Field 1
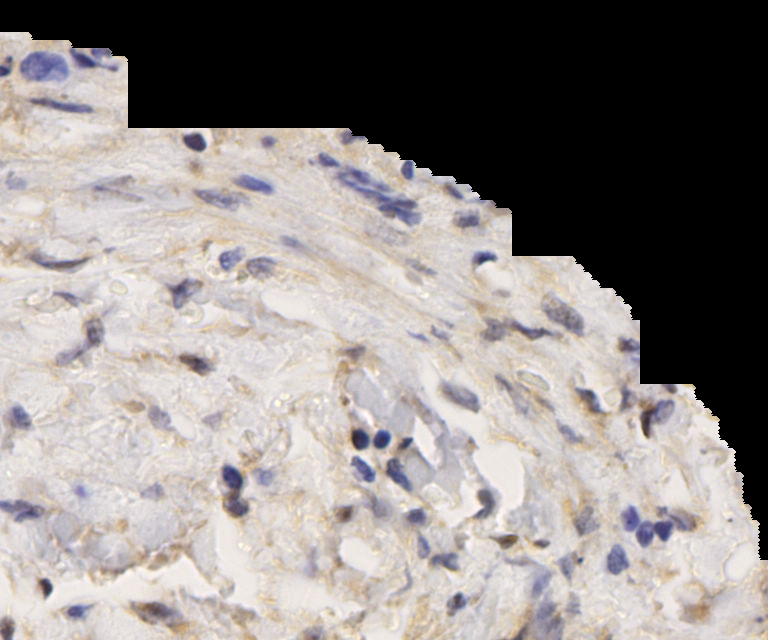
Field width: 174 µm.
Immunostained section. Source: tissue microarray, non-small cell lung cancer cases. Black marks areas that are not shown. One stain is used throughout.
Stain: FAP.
This field shows stromal tissue.
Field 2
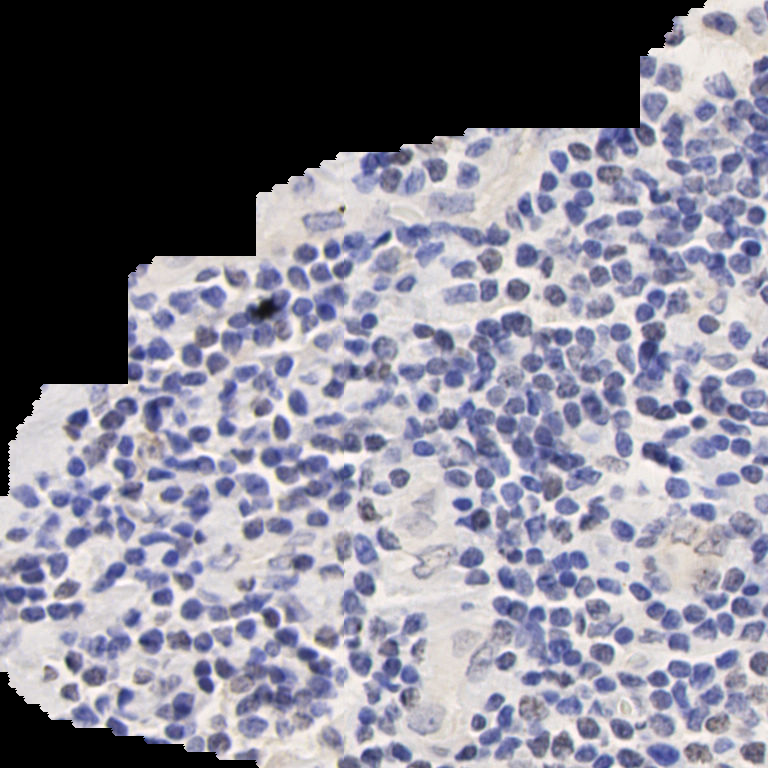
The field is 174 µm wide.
This field shows immune cells.
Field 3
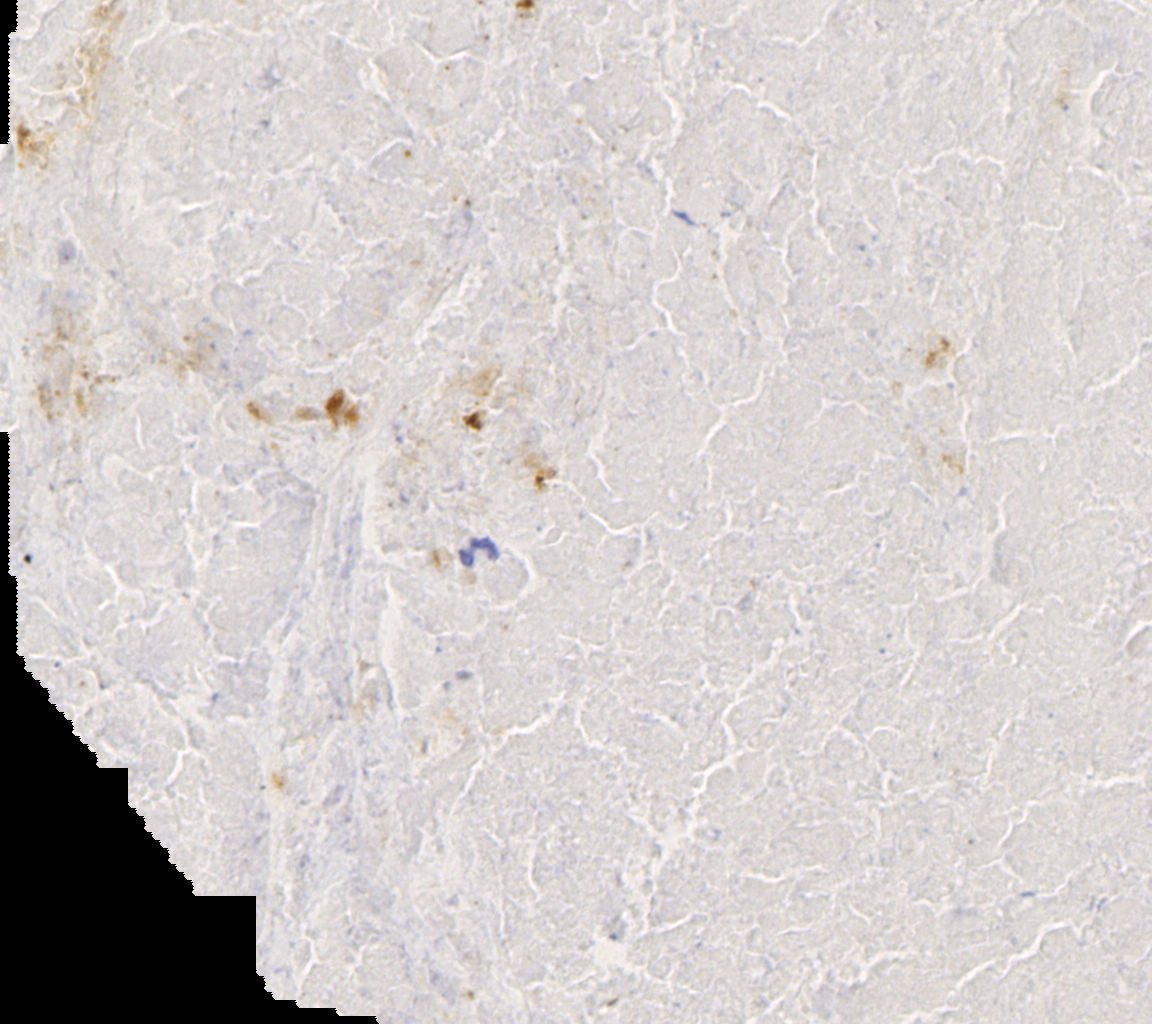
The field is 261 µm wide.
The region was marked as necrotic tissue.
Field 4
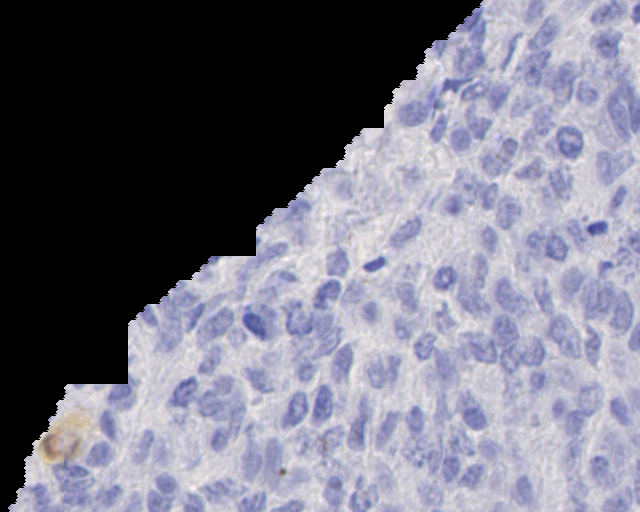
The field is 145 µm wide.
The field consists mainly of tumor tissue.